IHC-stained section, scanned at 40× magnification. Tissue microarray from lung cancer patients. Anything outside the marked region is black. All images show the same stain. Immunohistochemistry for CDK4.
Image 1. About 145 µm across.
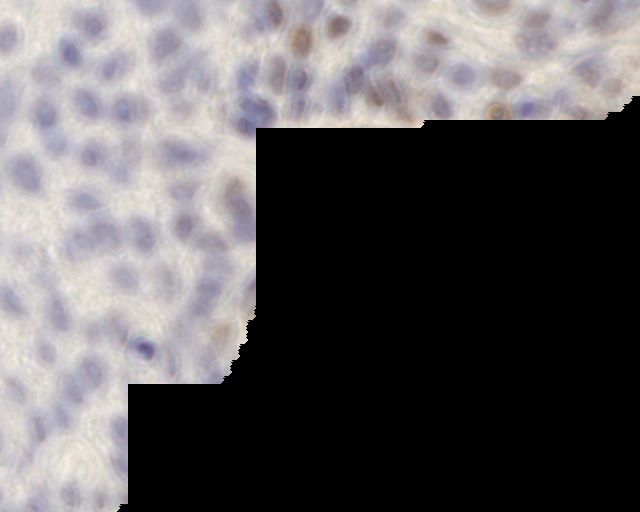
Tissue: tumor
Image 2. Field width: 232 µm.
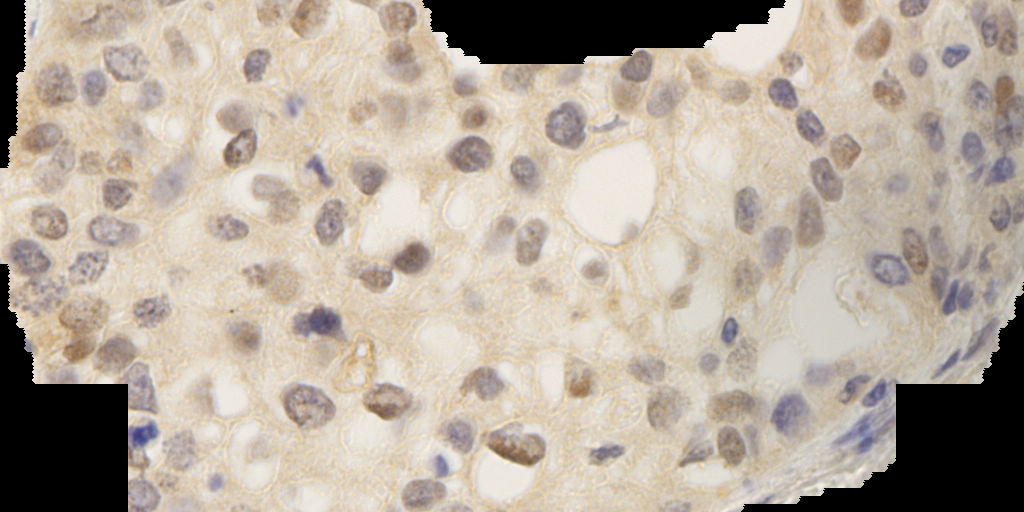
Tissue: tumor
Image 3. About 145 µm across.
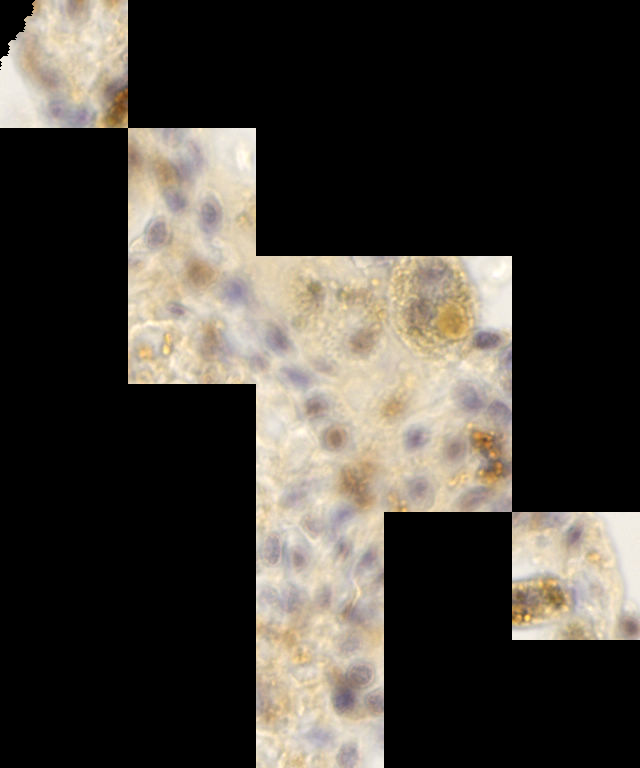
Tissue: alveoli
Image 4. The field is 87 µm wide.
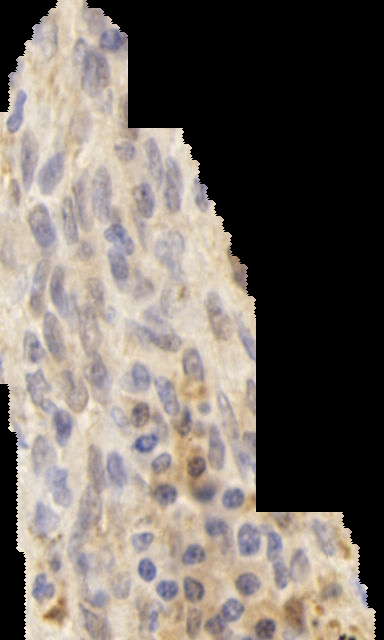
Tissue: stroma
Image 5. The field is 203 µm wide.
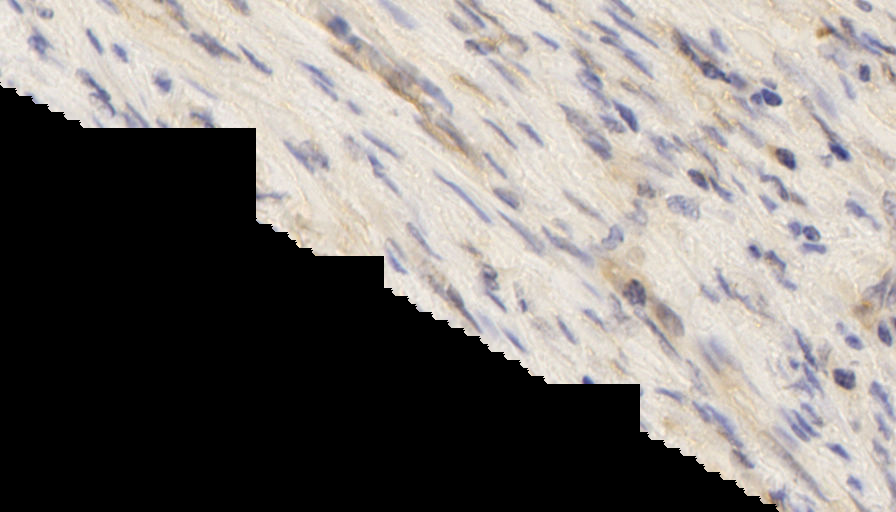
Tissue: stroma